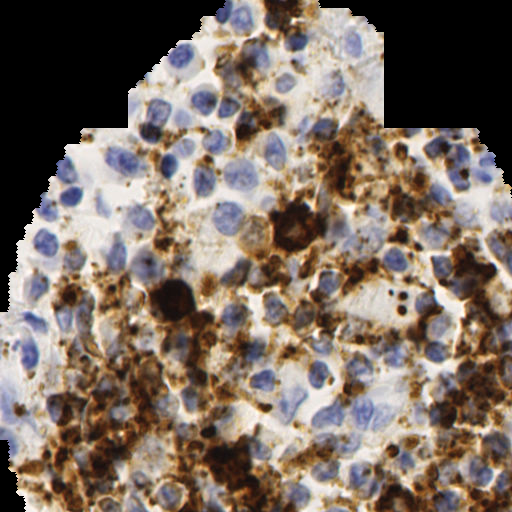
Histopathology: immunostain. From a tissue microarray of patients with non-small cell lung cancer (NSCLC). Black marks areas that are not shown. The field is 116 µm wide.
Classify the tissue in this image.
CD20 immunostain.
Immune cells.